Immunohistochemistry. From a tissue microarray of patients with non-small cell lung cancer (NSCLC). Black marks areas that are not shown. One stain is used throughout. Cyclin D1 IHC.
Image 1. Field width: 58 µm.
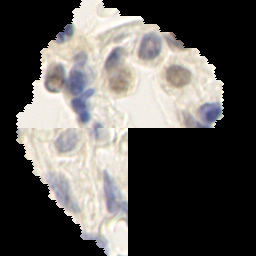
{"tissue": "alveoli"}
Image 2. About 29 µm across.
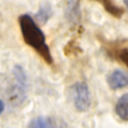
{"tissue": "alveoli"}
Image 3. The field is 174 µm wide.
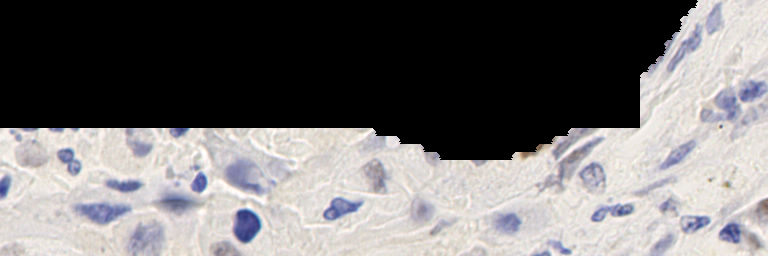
{"tissue": "stroma"}
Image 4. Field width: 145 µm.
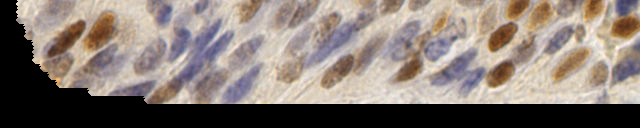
{"tissue": "tumor"}